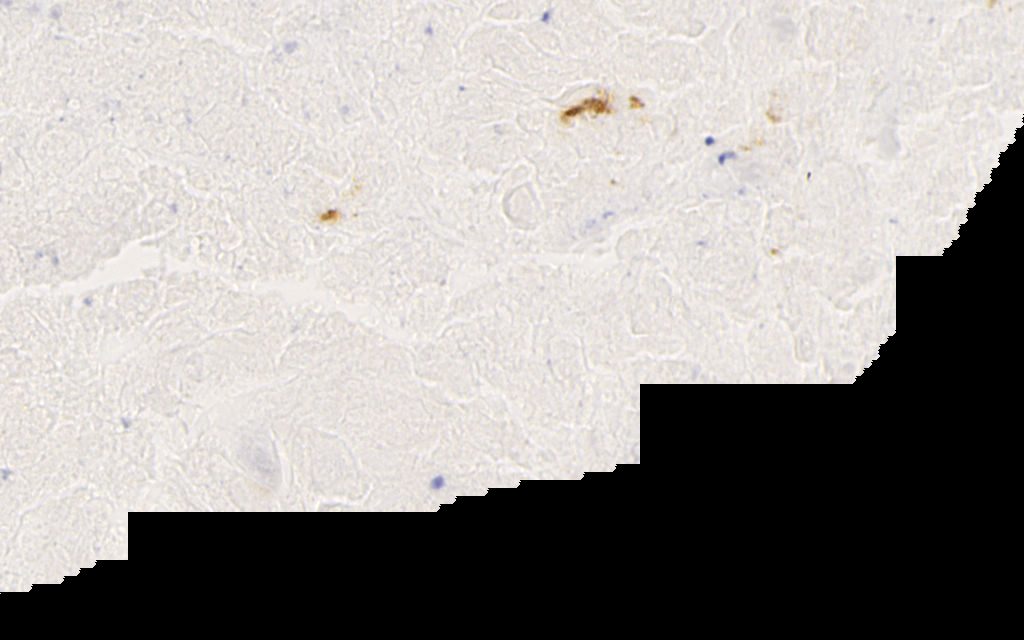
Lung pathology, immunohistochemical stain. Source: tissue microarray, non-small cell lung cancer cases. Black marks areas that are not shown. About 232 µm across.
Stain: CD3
Tissue: necrosis